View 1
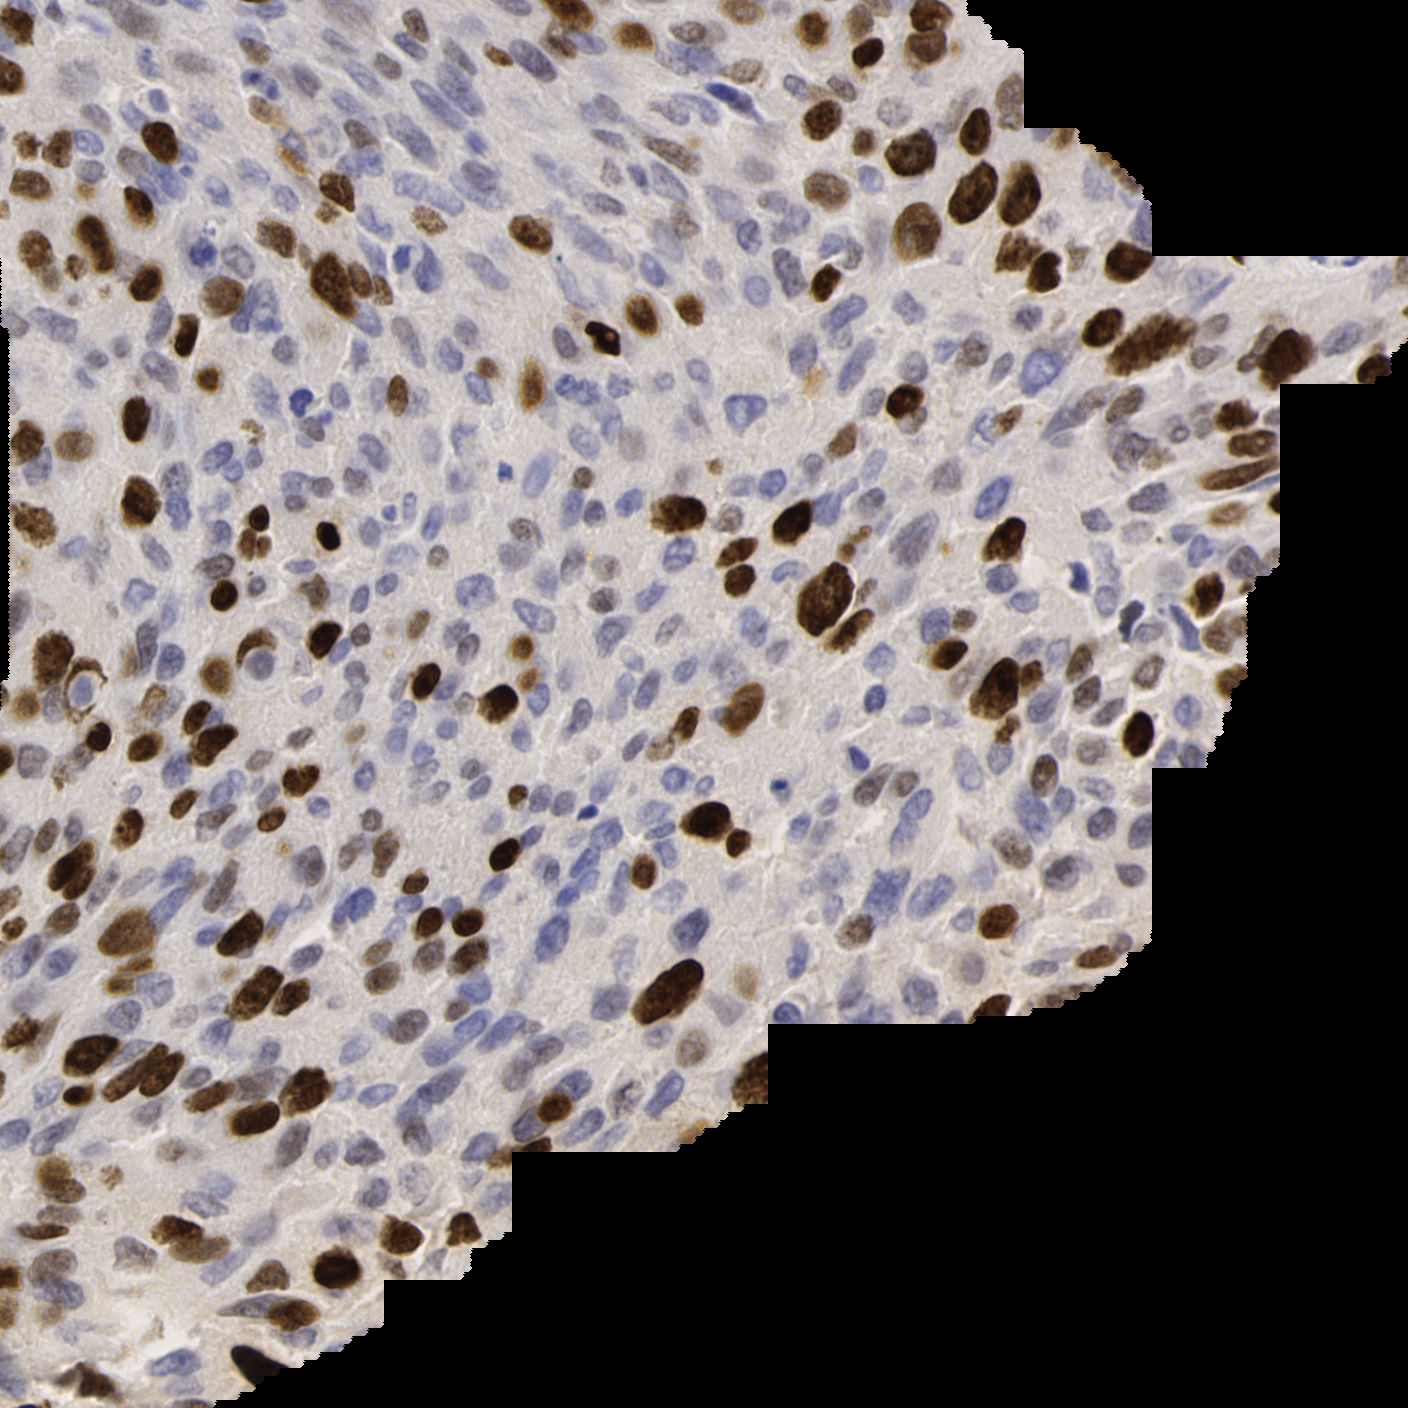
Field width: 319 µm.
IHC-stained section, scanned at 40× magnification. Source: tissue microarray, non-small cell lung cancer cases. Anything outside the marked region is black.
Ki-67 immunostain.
Tissue type: tumor.
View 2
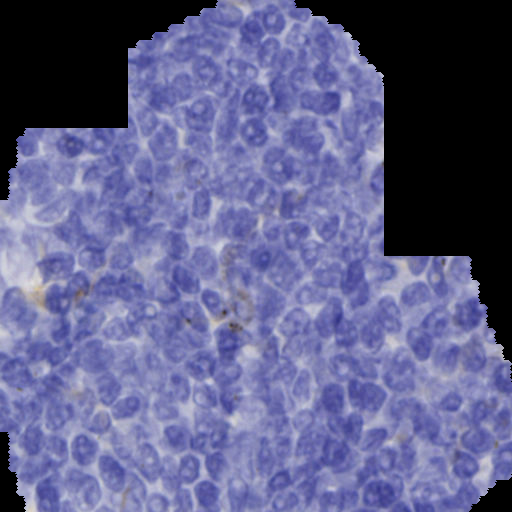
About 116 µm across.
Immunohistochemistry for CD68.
The region was marked as immune cells.
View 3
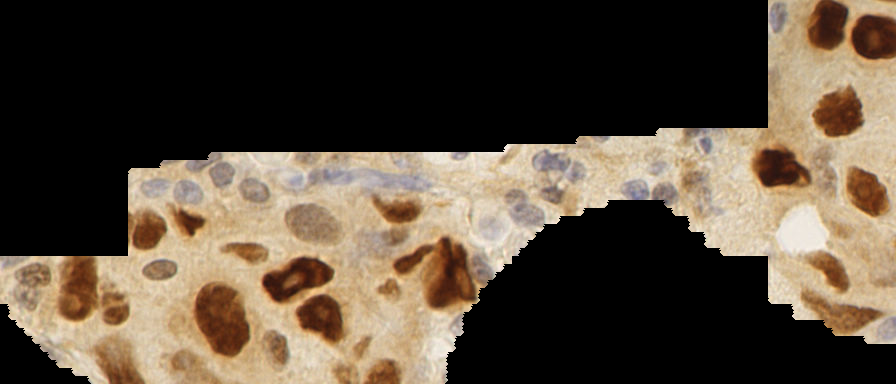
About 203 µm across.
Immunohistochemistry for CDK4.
Tumor.